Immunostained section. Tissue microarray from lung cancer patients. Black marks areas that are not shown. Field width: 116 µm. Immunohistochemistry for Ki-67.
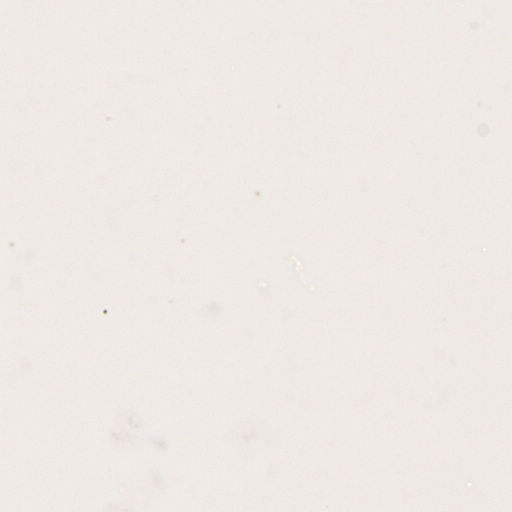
{"tissue": "background"}